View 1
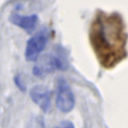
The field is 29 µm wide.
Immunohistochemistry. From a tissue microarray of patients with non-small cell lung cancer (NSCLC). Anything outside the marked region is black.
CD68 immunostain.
Tissue type: alveoli.
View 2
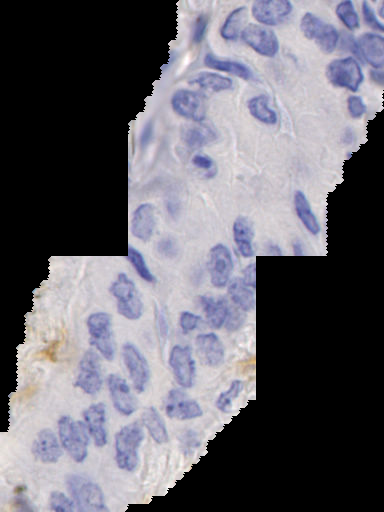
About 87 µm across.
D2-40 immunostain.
The field consists mainly of tumor cells.